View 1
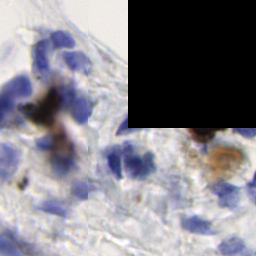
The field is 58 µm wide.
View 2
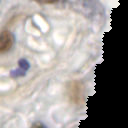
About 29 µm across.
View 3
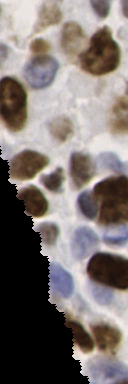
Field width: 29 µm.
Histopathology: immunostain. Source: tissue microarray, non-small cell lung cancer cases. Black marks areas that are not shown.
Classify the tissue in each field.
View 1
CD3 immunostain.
Alveolar tissue.
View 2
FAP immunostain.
Alveolar tissue.
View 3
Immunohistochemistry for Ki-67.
Tumor tissue.